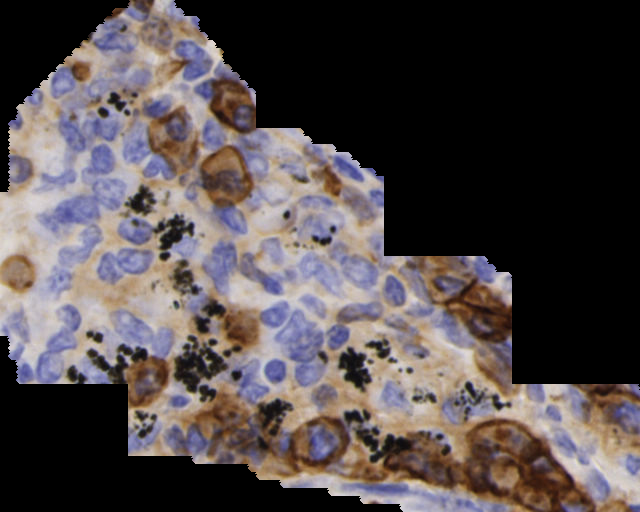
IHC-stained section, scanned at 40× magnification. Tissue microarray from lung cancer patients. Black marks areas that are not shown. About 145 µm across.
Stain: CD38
Tissue: immune cells